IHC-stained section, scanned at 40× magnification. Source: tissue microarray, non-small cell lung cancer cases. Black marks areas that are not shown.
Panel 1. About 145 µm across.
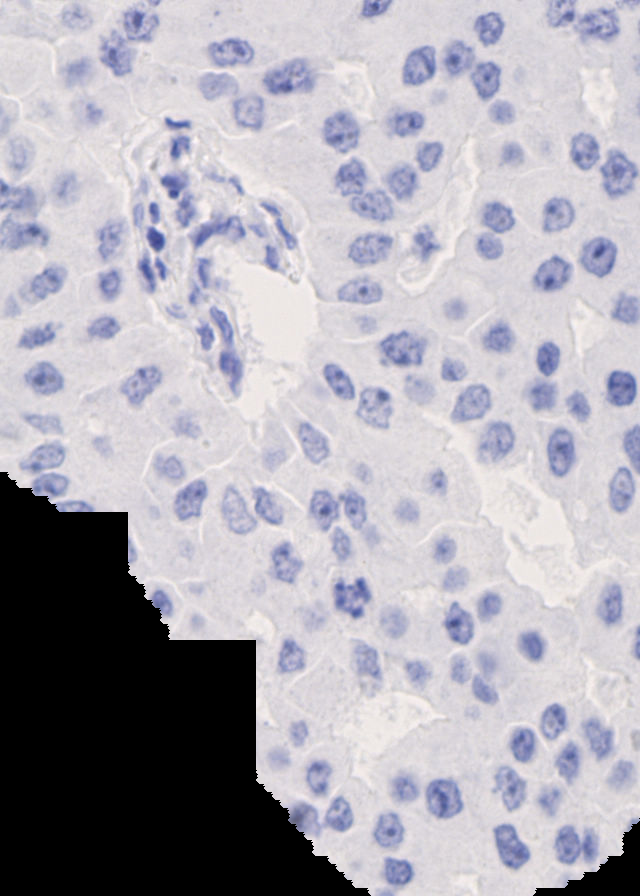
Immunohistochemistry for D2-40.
Tissue type: tumor tissue.
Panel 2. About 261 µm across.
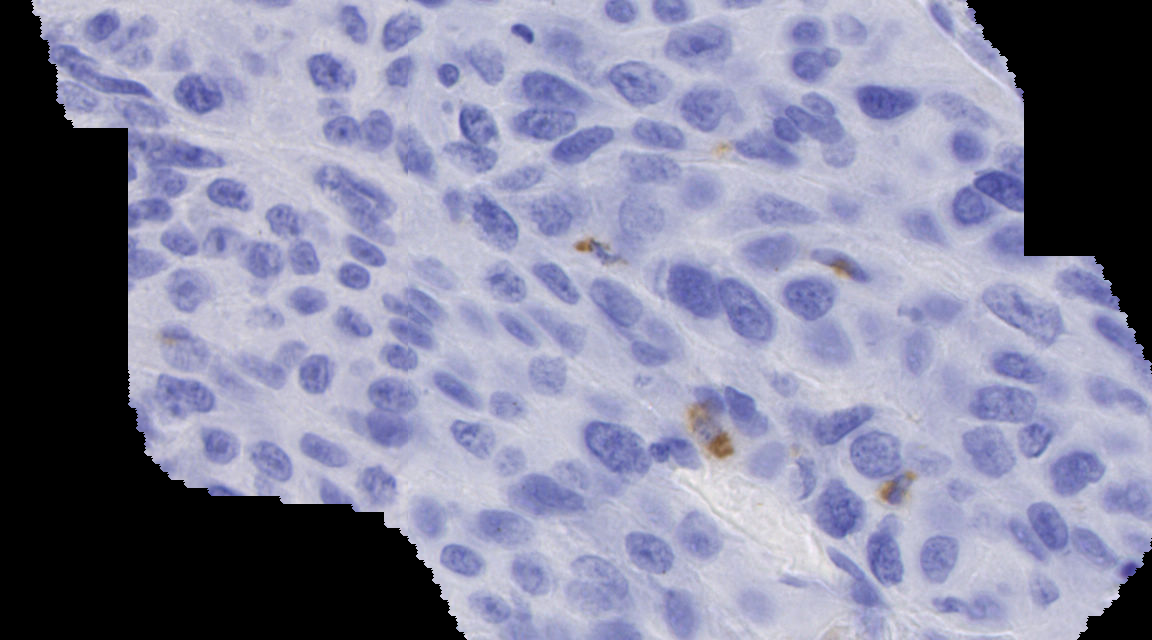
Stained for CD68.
Tumor tissue.
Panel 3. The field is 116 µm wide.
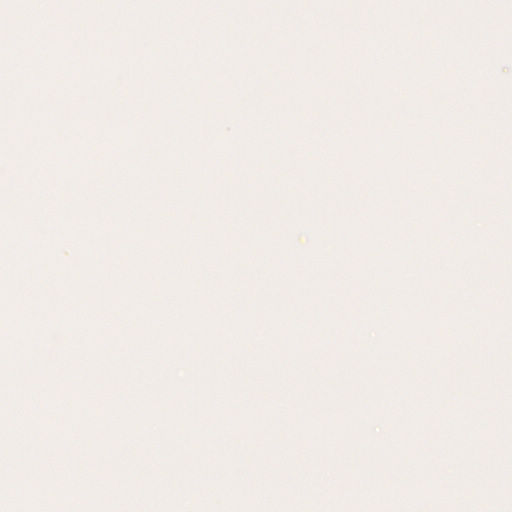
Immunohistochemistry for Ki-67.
Tissue type: background.
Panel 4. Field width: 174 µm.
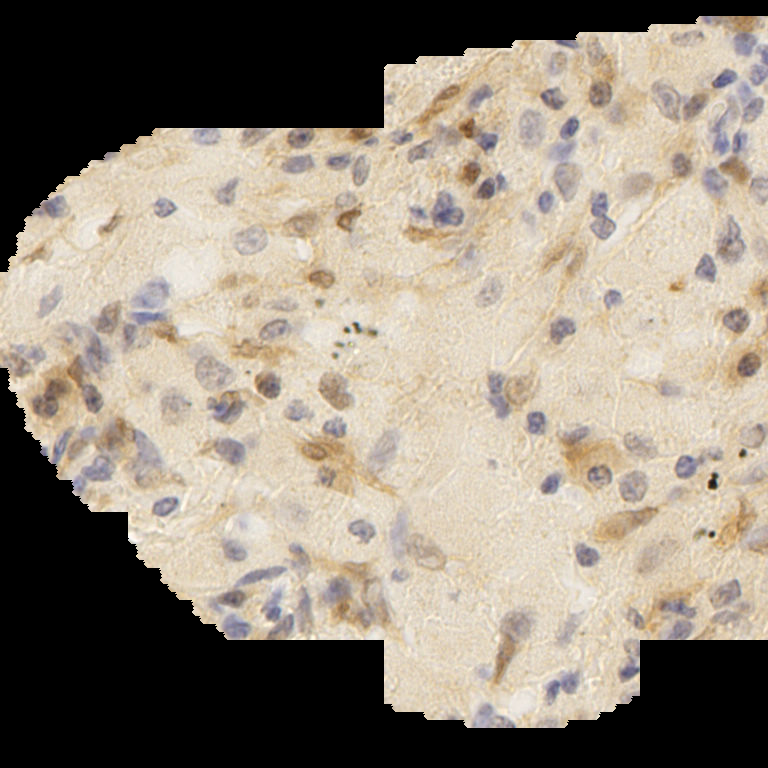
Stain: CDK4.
Stromal tissue.
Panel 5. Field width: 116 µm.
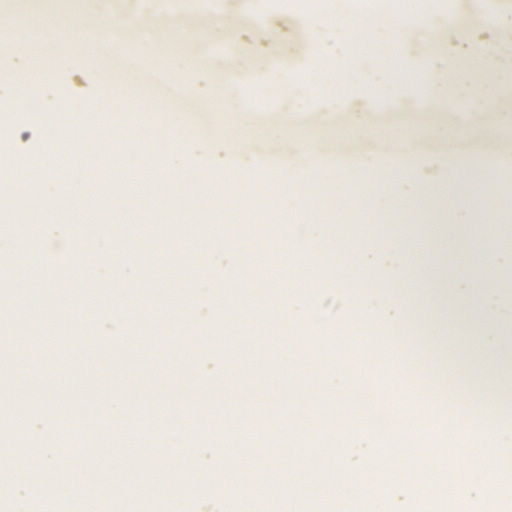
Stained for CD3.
Background.
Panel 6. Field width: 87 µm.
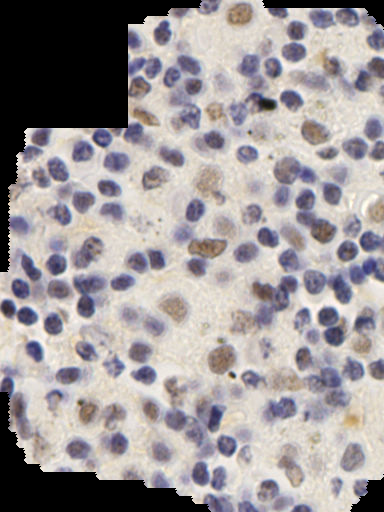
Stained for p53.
The region was marked as immune cells.